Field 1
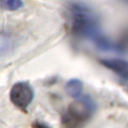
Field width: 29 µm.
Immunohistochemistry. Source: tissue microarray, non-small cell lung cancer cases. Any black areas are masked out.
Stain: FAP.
The field consists mainly of alveolar tissue.
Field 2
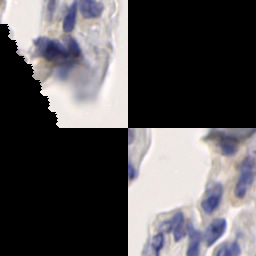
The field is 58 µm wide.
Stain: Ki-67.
Predominantly alveolar tissue.
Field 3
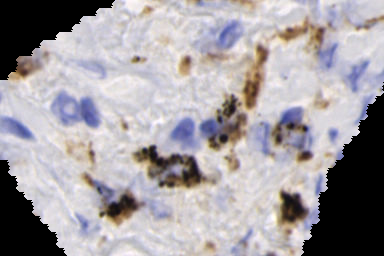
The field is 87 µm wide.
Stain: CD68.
This field shows stromal tissue.